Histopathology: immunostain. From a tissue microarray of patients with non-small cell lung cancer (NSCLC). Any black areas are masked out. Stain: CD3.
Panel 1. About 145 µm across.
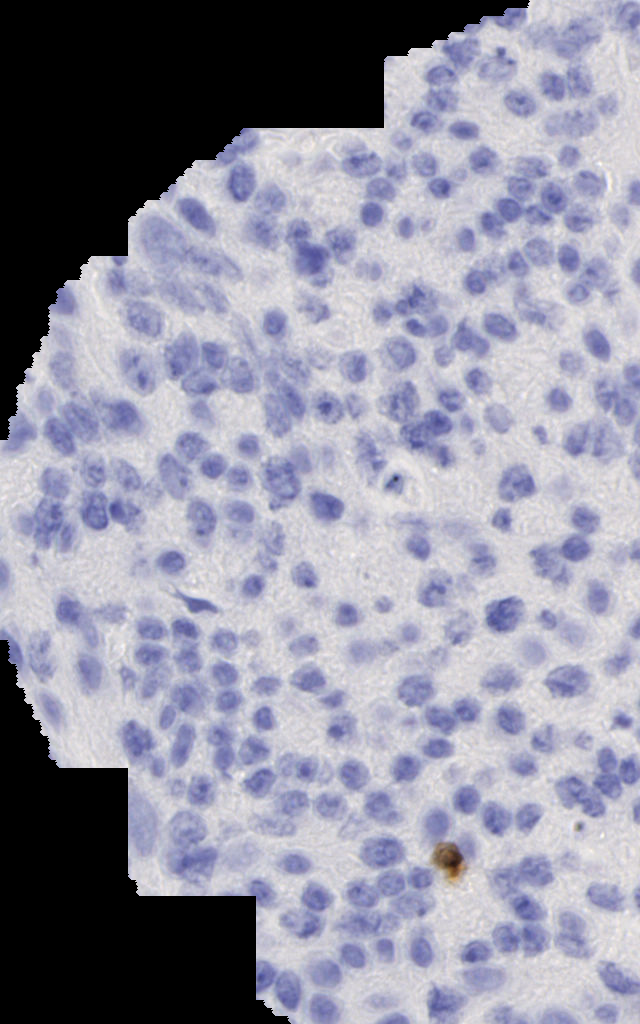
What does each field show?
Tumor cells.
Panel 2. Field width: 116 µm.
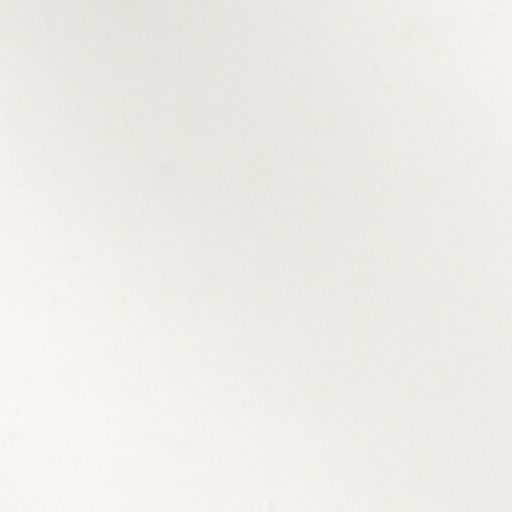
Background.
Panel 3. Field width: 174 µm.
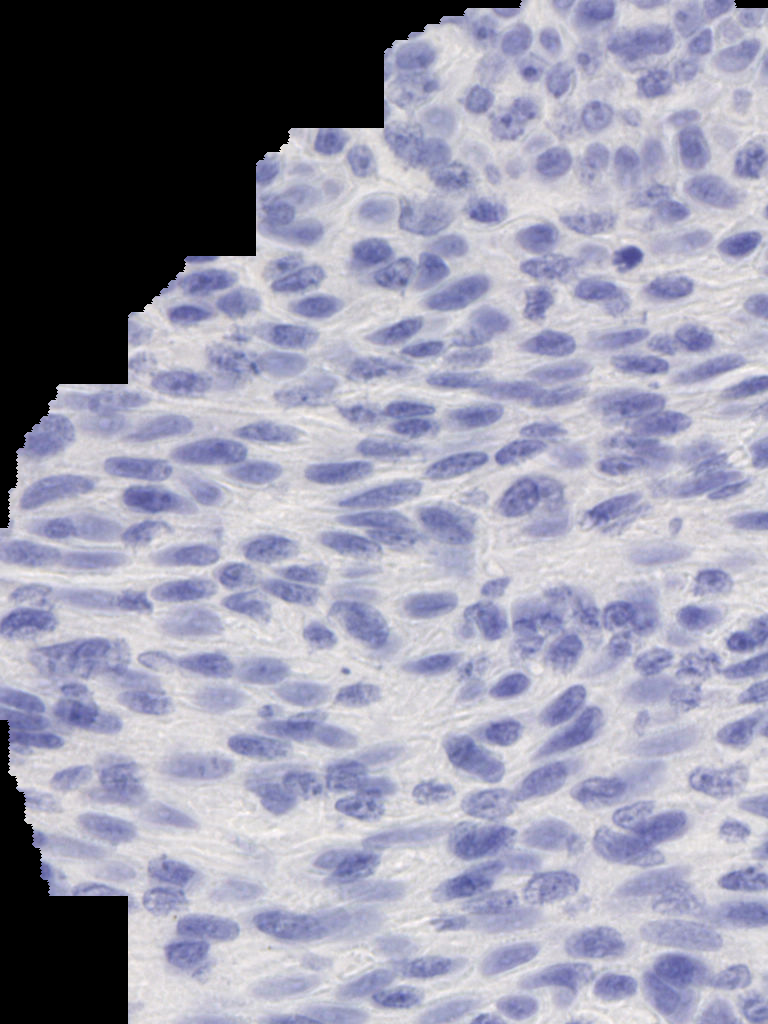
Tumor cells.